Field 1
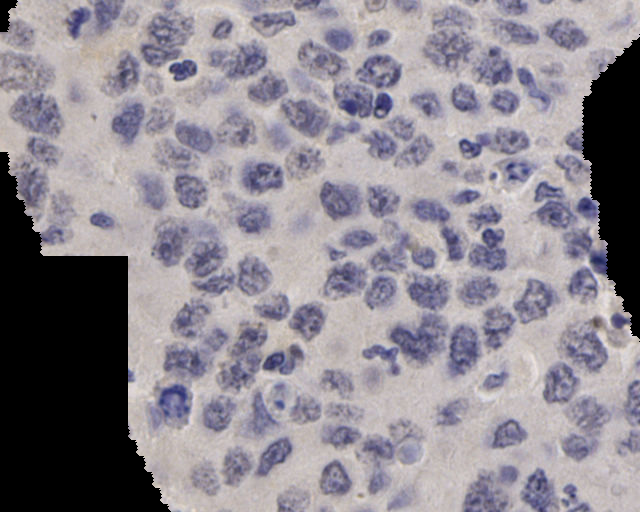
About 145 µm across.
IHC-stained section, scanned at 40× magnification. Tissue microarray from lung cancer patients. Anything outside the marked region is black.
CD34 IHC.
The field consists mainly of tumor cells.
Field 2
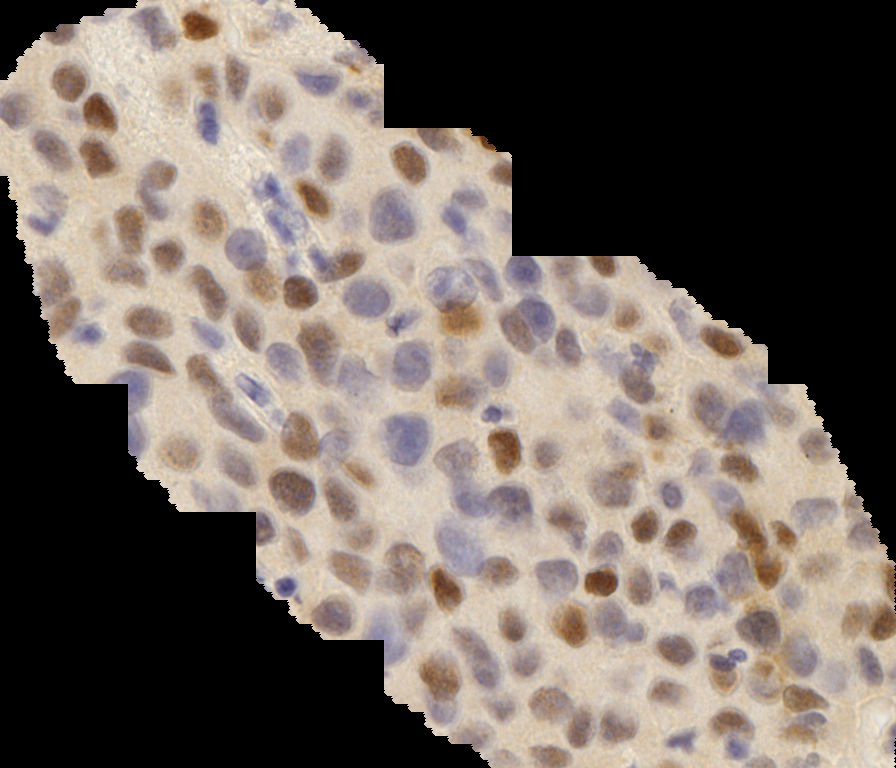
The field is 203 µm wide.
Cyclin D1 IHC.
The field consists mainly of tumor cells.
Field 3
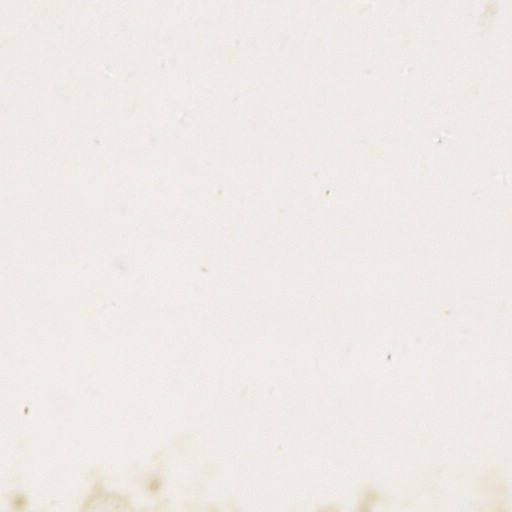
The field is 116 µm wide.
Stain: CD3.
Labeled "background".
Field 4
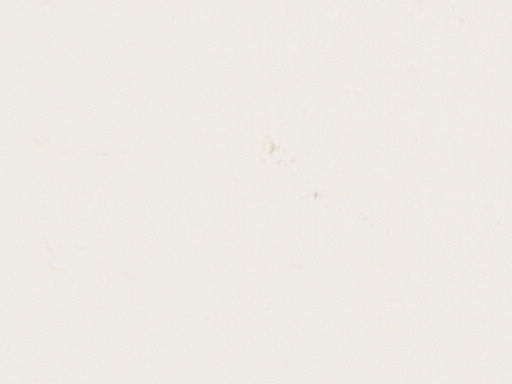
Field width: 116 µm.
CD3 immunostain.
Tissue type: background.